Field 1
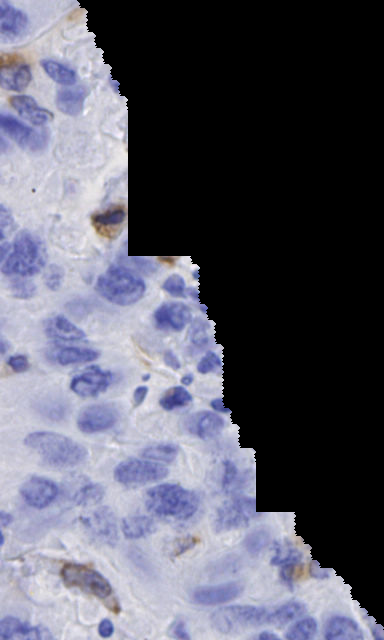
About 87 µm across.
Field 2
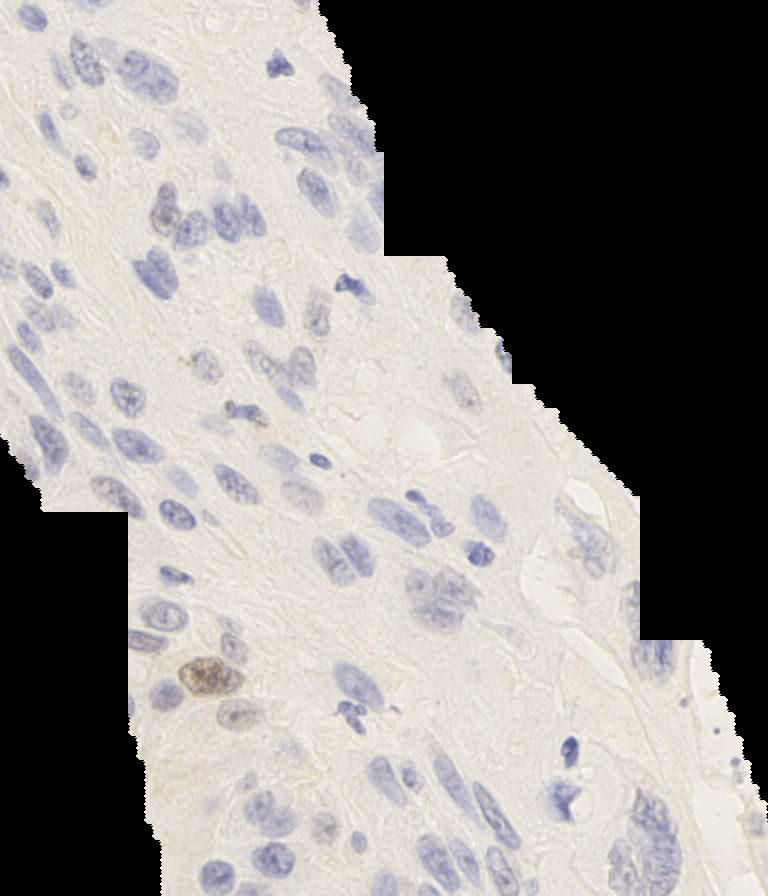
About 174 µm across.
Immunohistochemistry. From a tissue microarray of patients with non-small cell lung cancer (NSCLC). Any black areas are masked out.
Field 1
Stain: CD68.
This field shows tumor.
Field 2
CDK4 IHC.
This field shows tumor.